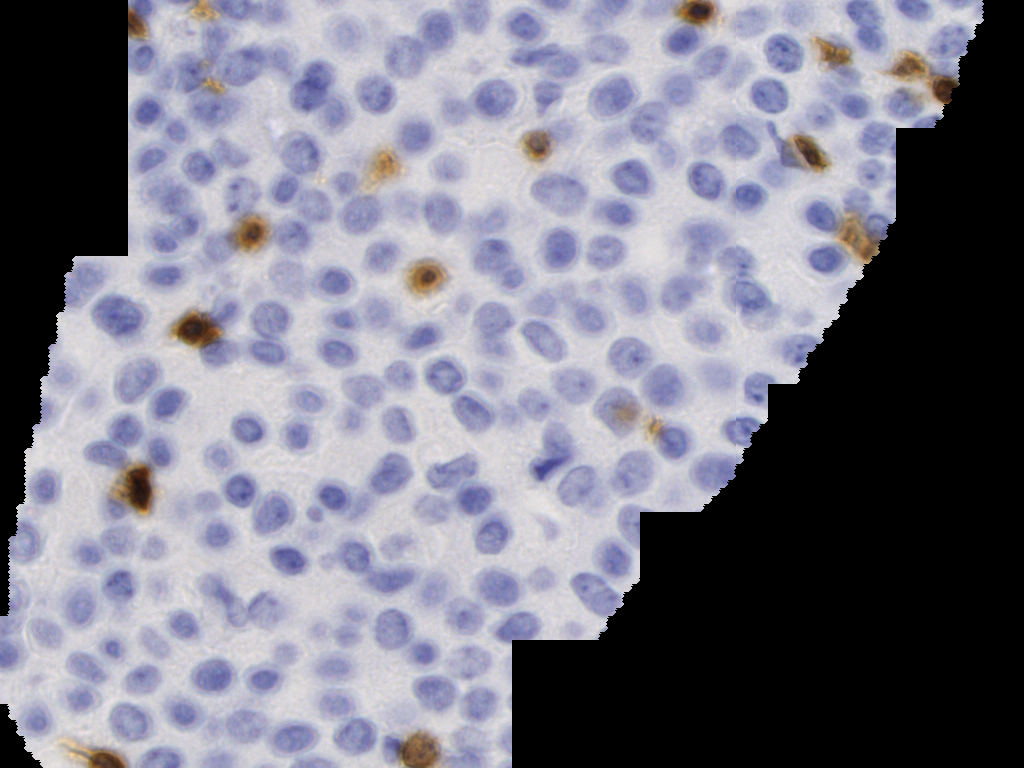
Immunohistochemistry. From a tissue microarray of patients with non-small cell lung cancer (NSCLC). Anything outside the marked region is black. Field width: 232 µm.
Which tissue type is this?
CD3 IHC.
Tumor.